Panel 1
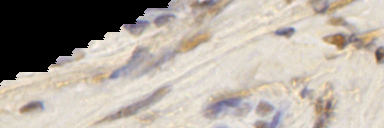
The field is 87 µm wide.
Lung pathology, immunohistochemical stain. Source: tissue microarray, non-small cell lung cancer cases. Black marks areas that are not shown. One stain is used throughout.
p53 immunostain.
Stromal tissue.
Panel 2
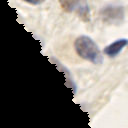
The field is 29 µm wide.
The region was marked as alveolar tissue.